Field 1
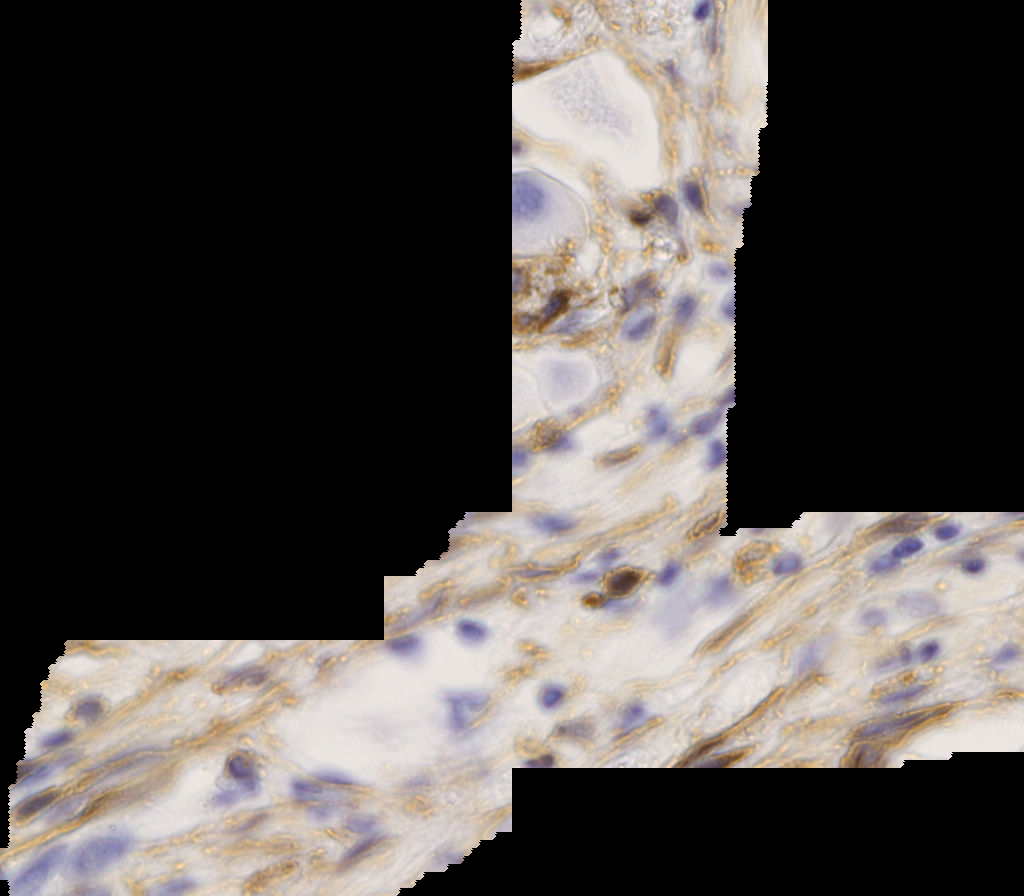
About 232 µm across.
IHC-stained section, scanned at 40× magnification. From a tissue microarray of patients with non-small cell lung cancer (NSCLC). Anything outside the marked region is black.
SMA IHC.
The field consists mainly of stroma.
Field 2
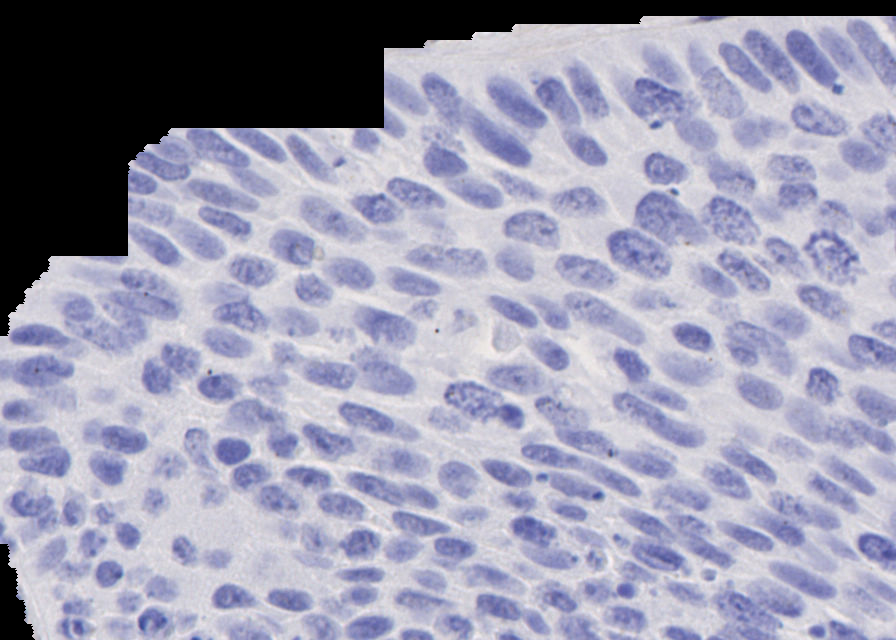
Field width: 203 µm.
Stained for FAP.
The field consists mainly of tumor cells.
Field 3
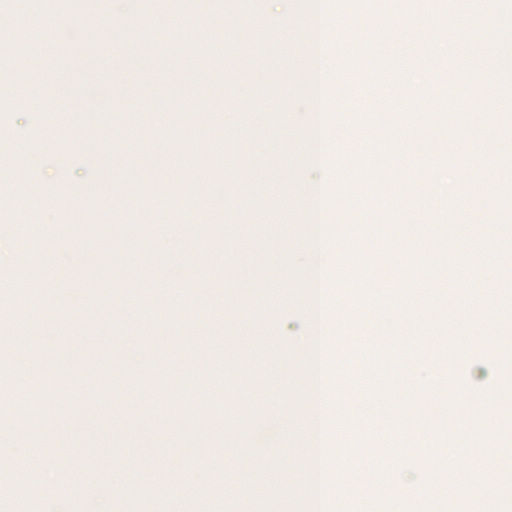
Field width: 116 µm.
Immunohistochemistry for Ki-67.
Tissue type: background.